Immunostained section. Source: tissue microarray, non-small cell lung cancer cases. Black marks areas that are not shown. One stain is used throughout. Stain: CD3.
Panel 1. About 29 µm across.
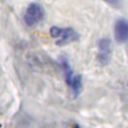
{"tissue": "alveoli"}
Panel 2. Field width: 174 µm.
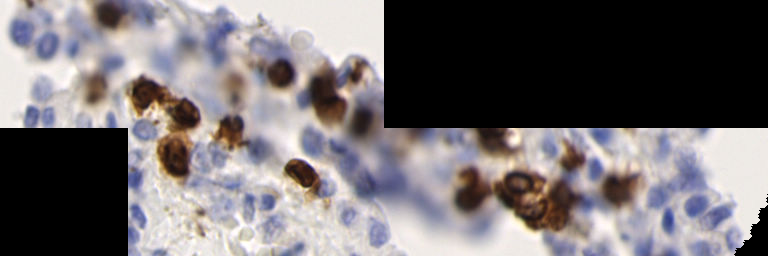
{"tissue": "alveoli"}